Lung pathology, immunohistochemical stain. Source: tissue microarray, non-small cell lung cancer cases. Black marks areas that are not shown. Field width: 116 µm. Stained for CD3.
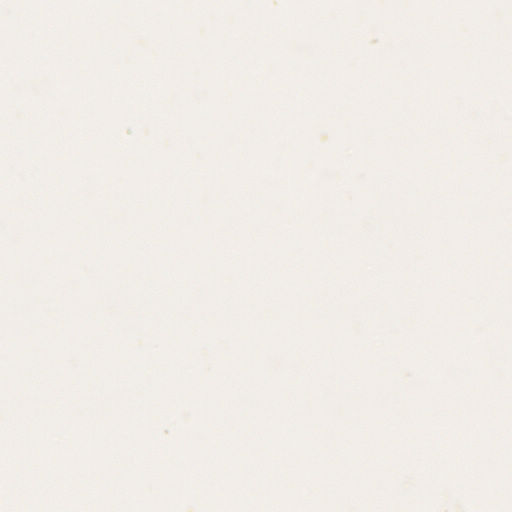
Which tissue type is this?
Background.